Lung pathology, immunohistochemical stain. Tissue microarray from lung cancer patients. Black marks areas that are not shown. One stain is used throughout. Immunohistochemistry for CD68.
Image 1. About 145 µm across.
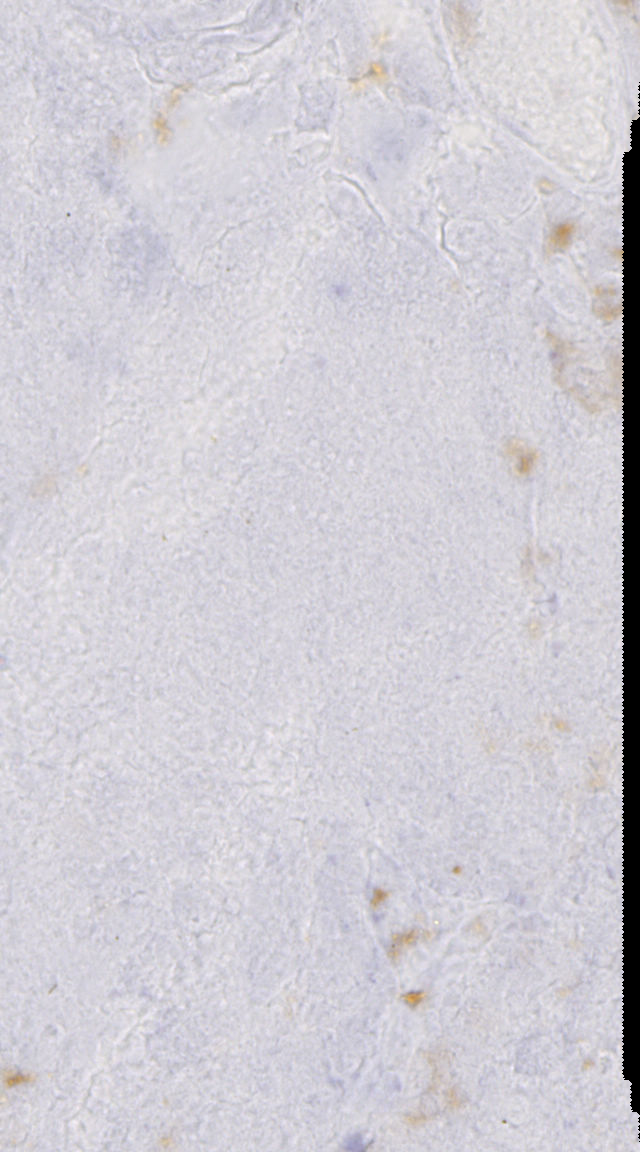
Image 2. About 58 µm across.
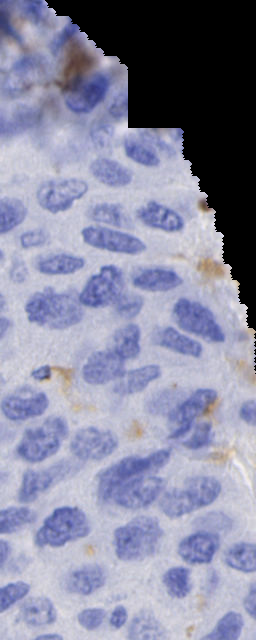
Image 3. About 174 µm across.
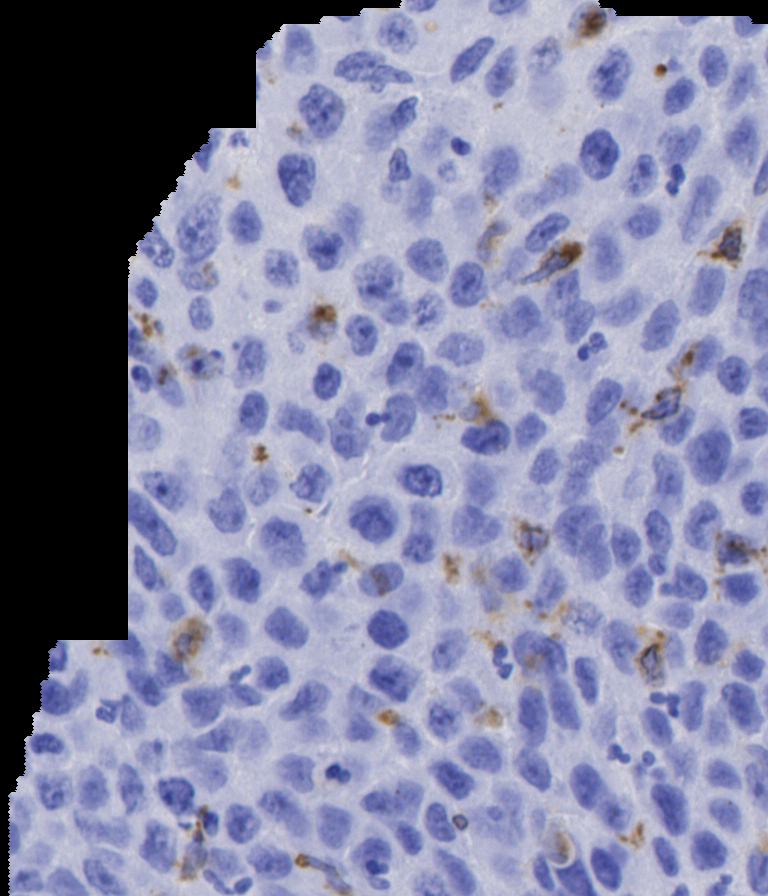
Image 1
The region was marked as necrosis.
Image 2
Predominantly tumor cells.
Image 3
This field shows tumor cells.